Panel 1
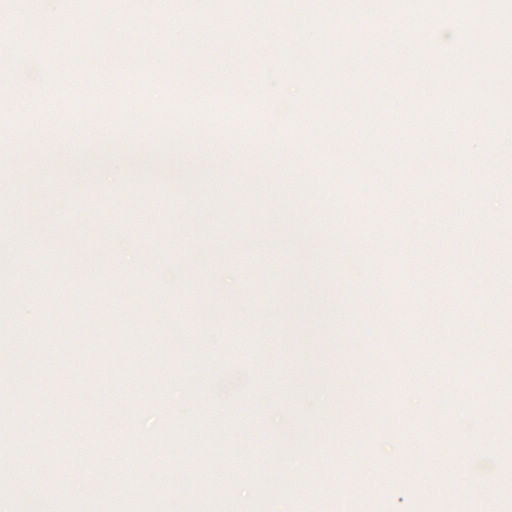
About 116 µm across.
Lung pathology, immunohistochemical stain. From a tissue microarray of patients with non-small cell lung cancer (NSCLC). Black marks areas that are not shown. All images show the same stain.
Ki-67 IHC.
Background.
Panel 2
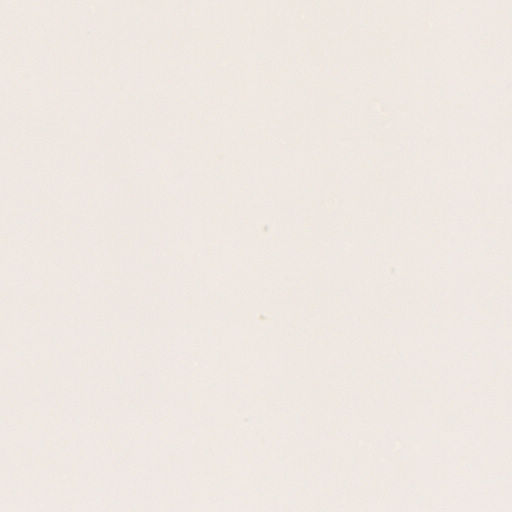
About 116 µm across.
Background.
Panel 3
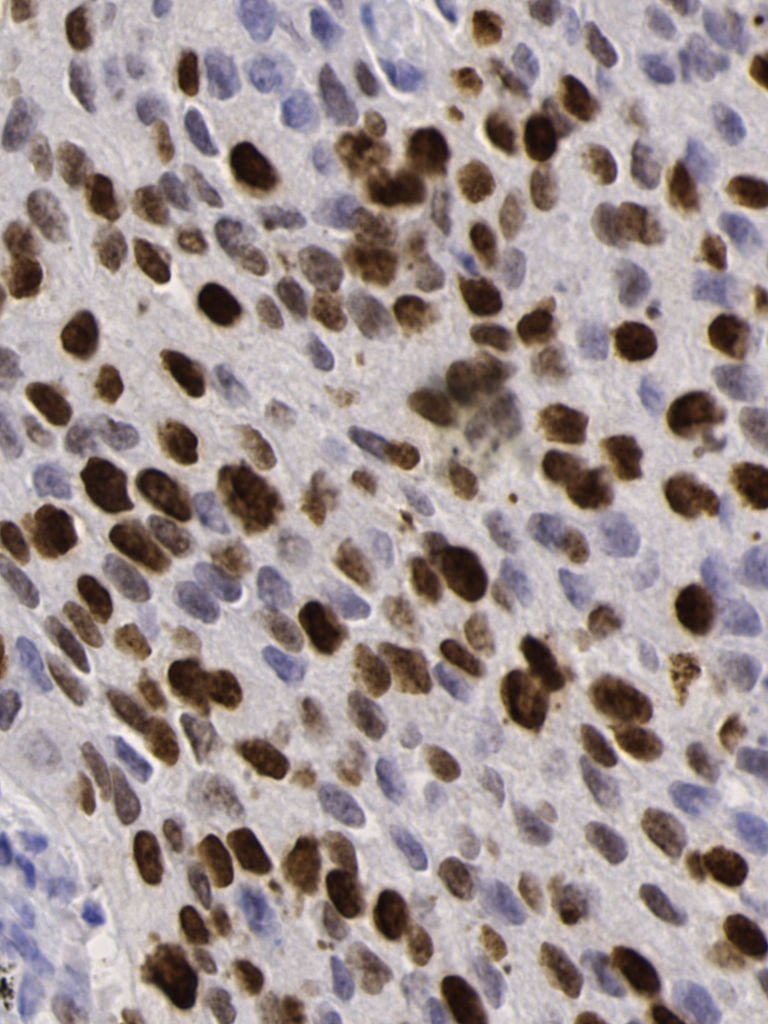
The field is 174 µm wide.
Tumor tissue.
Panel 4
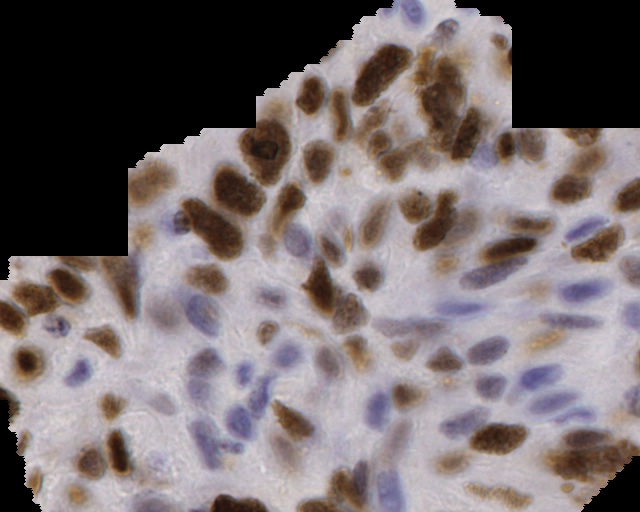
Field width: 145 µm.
The field consists mainly of tumor tissue.